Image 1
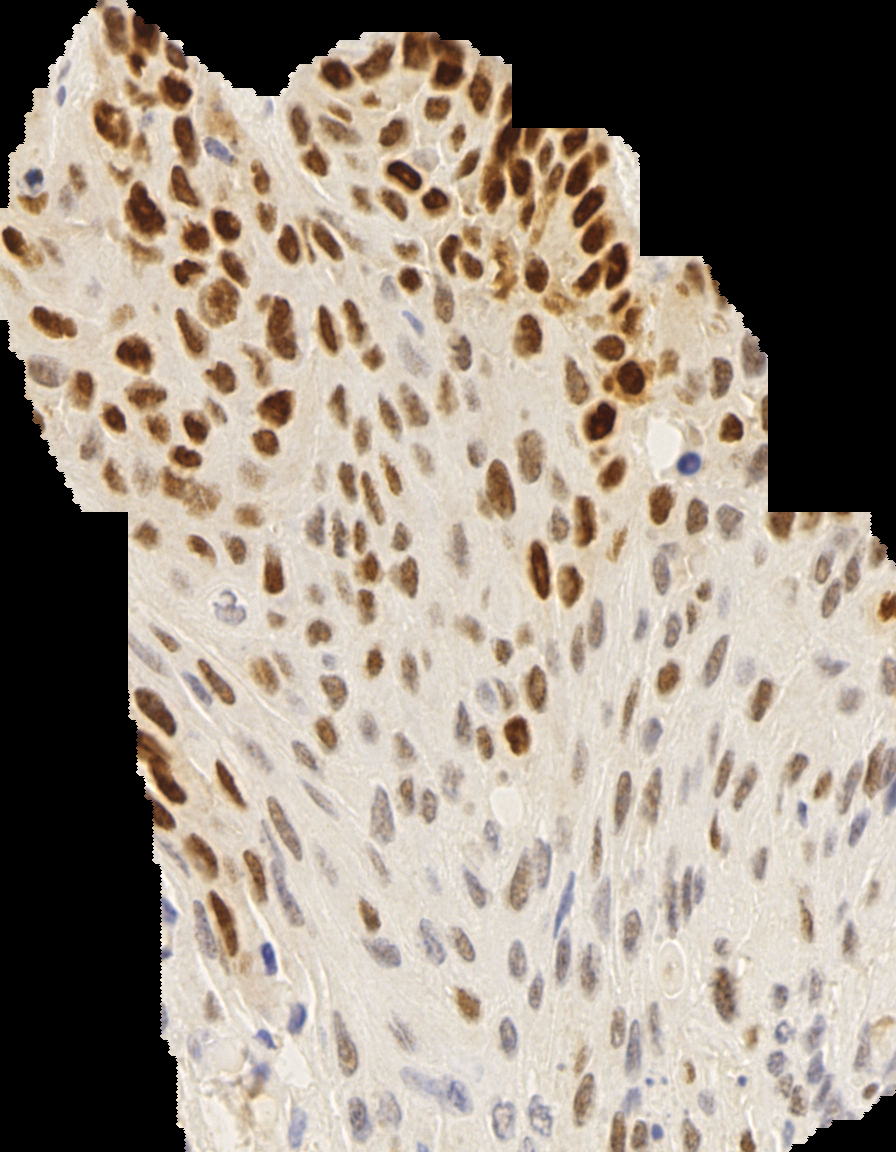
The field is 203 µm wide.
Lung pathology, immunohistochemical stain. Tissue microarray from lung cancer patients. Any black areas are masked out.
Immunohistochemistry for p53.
The field consists mainly of tumor tissue.
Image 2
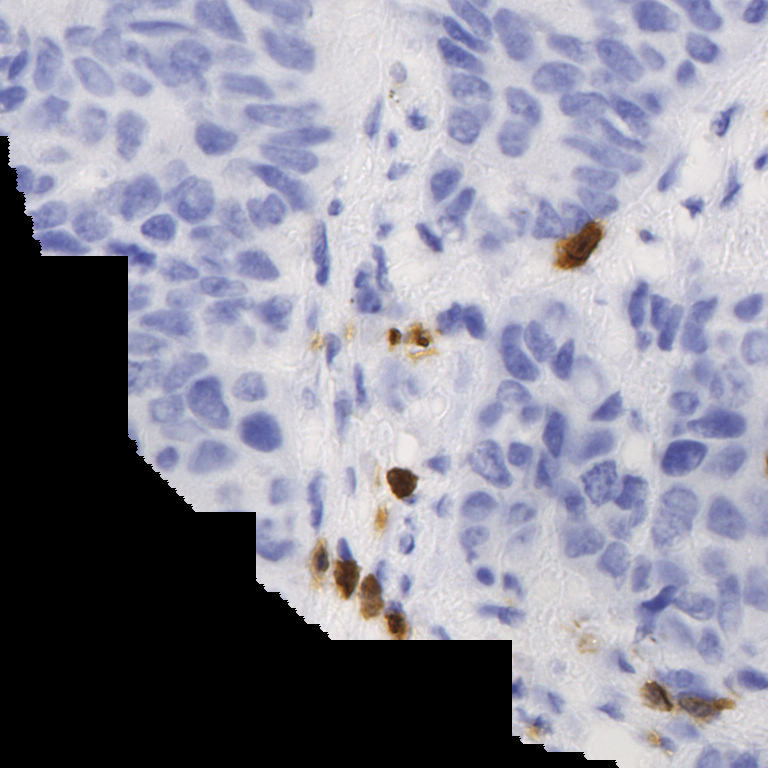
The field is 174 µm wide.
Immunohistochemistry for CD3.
This field shows tumor tissue.
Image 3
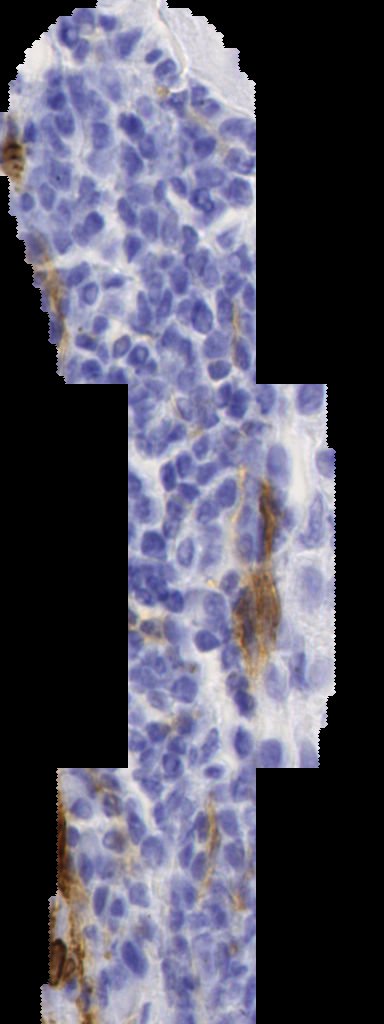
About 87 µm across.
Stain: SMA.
Predominantly immune cells.
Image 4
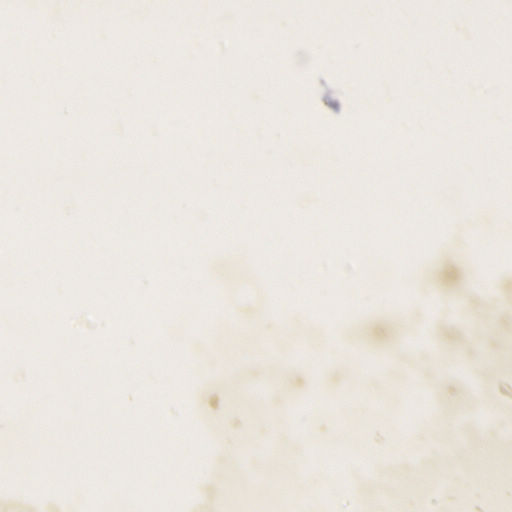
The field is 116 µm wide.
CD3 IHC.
Labeled "background".